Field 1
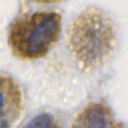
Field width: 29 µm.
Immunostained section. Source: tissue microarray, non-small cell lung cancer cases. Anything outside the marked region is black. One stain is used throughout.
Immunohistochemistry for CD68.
The region was marked as alveolar tissue.
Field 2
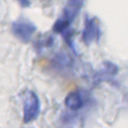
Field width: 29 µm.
This field shows alveolar tissue.